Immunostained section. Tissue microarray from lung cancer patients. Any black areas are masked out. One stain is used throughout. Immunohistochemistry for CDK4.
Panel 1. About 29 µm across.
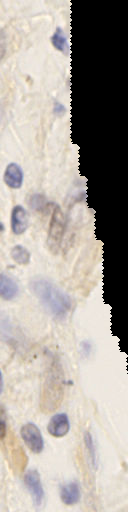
The field consists mainly of stroma.
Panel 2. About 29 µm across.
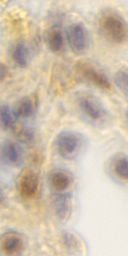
Tissue type: alveolar tissue.
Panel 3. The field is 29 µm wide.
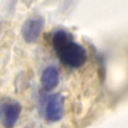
The region was marked as alveolar tissue.